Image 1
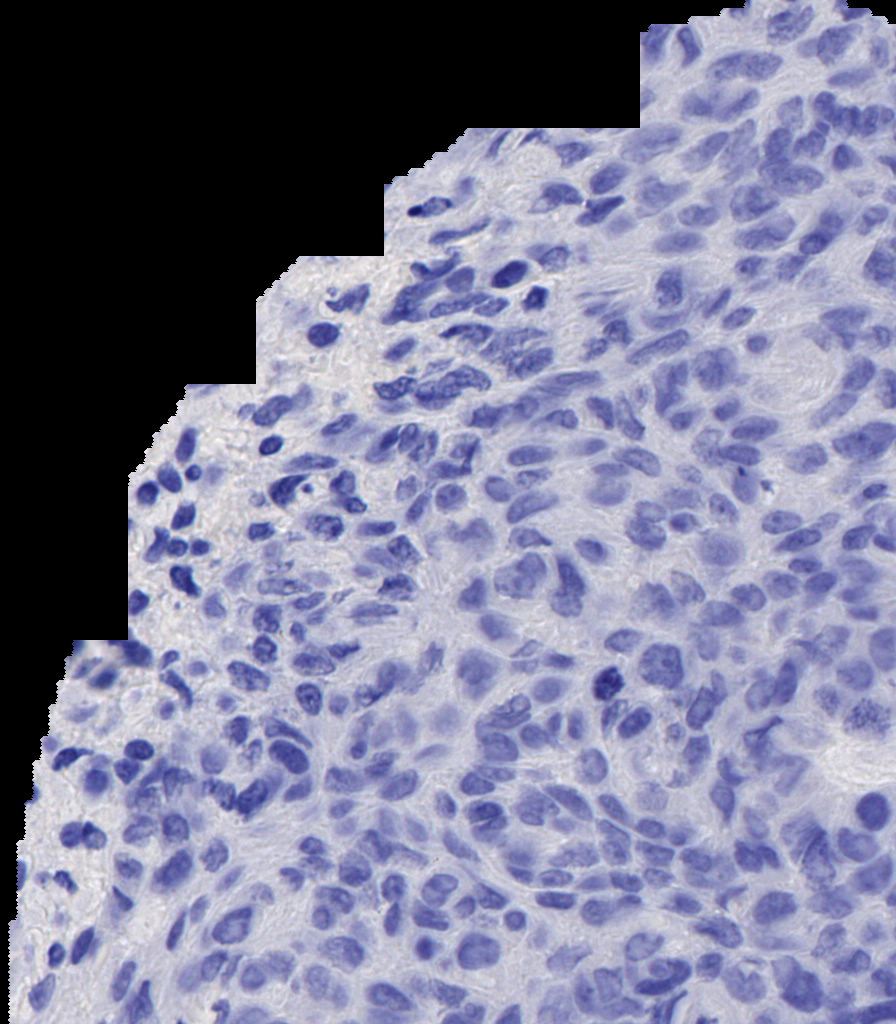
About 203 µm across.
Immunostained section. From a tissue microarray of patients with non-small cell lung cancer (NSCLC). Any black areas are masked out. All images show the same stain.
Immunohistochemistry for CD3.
Tumor cells.
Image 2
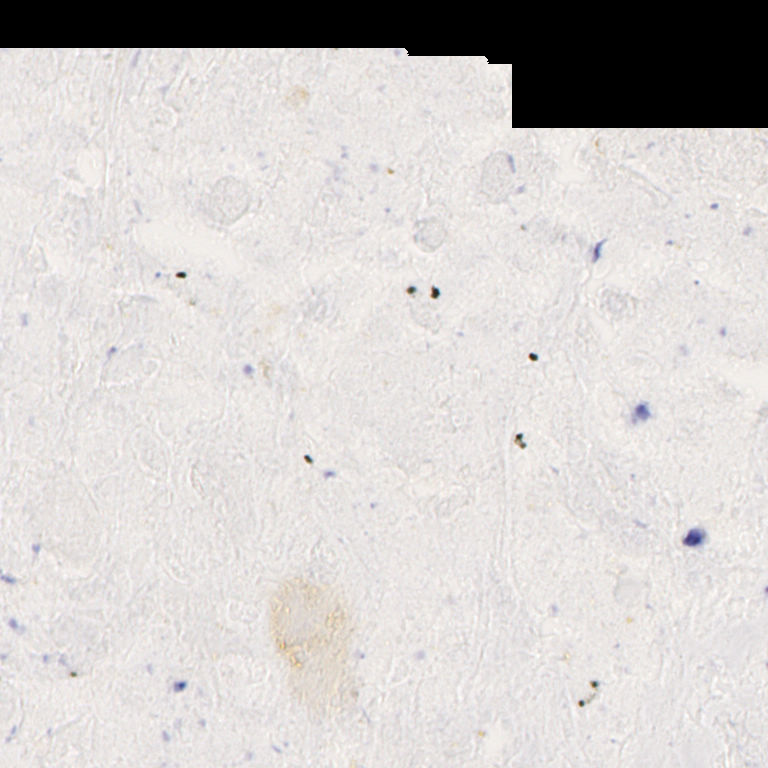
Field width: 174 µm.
This field shows necrotic tissue.
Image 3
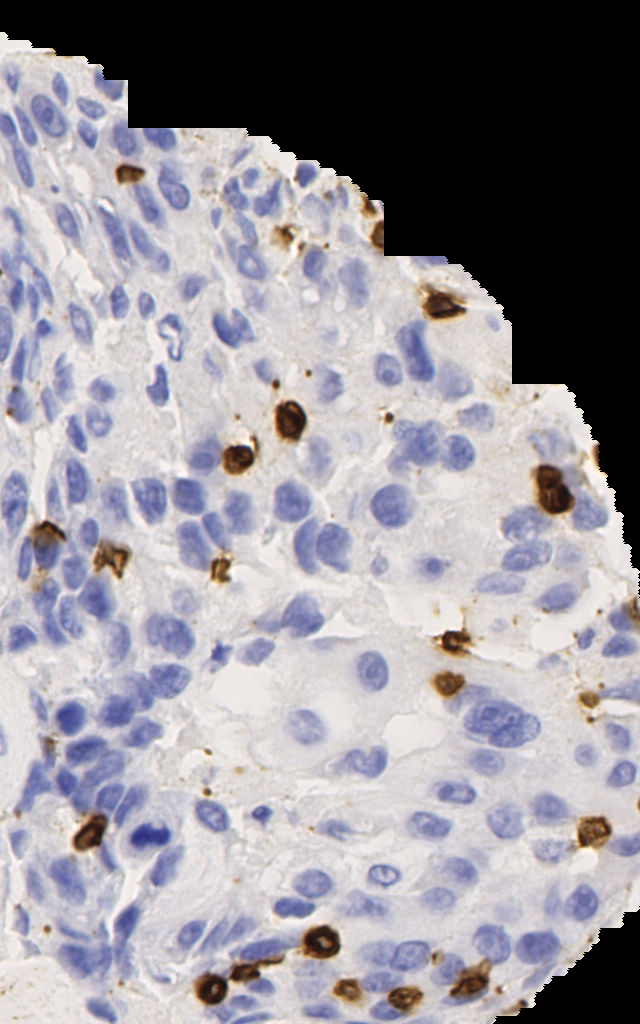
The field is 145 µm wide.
The field consists mainly of tumor cells.